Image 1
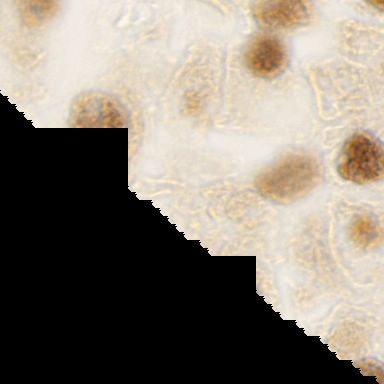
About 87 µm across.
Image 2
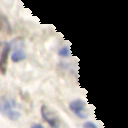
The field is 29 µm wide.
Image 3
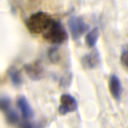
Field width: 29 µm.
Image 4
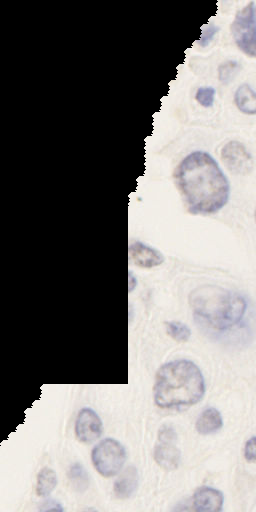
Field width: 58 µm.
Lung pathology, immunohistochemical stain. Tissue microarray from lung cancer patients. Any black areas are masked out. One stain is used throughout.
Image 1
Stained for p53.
This field shows tumor cells.
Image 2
The field consists mainly of alveoli.
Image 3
Predominantly alveoli.
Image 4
Predominantly tumor cells.